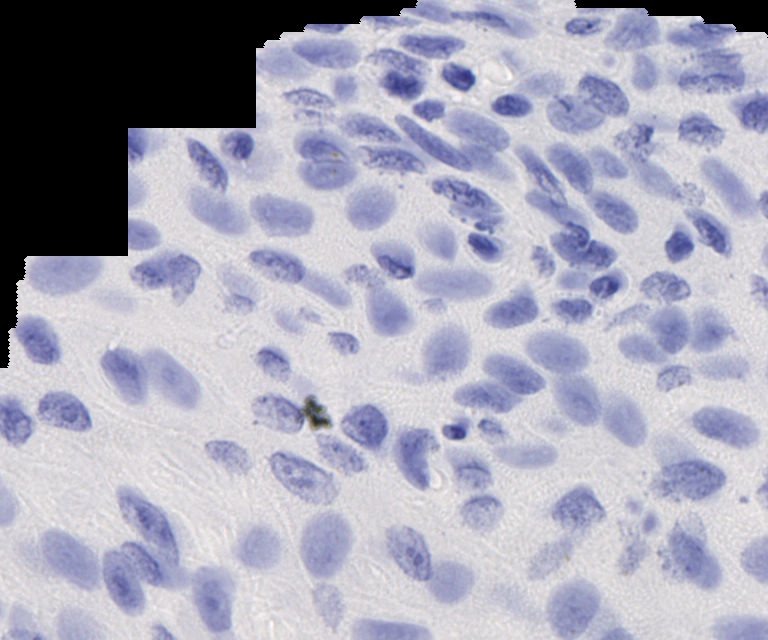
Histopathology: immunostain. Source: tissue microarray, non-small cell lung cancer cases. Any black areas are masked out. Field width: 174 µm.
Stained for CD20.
The field consists mainly of tumor cells.